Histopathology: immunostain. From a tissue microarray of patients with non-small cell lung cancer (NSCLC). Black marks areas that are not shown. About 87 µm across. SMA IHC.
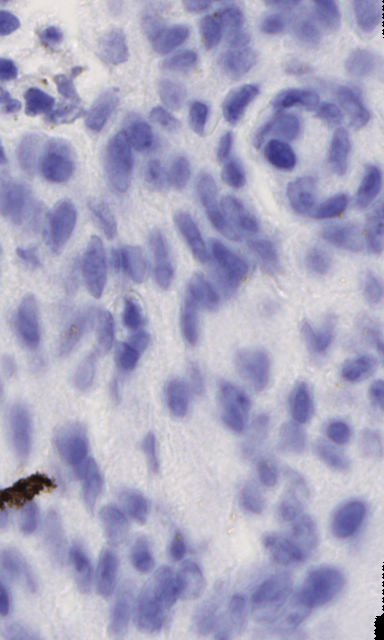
{"tissue": "tumor"}